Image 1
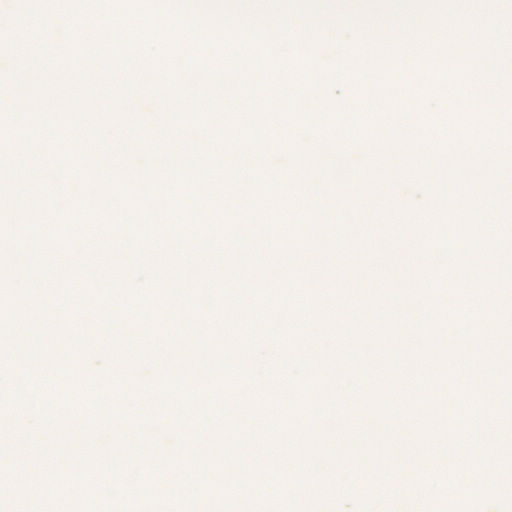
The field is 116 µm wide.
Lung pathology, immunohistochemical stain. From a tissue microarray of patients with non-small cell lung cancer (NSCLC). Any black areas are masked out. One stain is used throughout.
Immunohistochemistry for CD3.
{"tissue": "background"}
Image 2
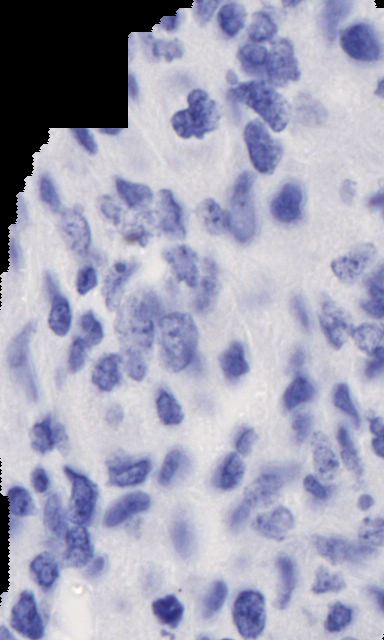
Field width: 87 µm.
{"tissue": "tumor"}